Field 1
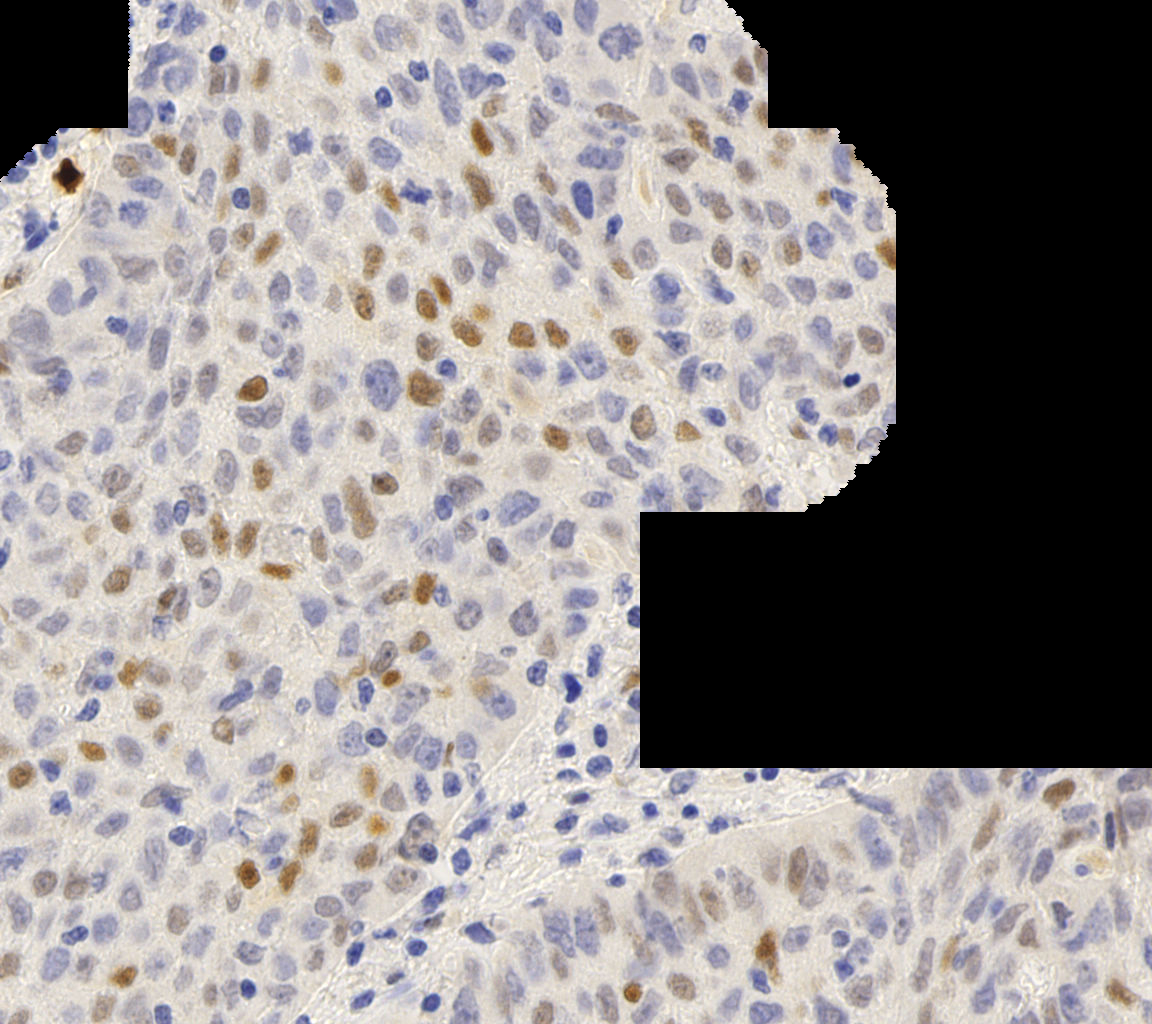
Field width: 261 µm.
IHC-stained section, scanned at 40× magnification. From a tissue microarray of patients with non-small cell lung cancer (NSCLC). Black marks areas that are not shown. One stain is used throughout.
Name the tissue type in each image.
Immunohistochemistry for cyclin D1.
Tumor tissue.
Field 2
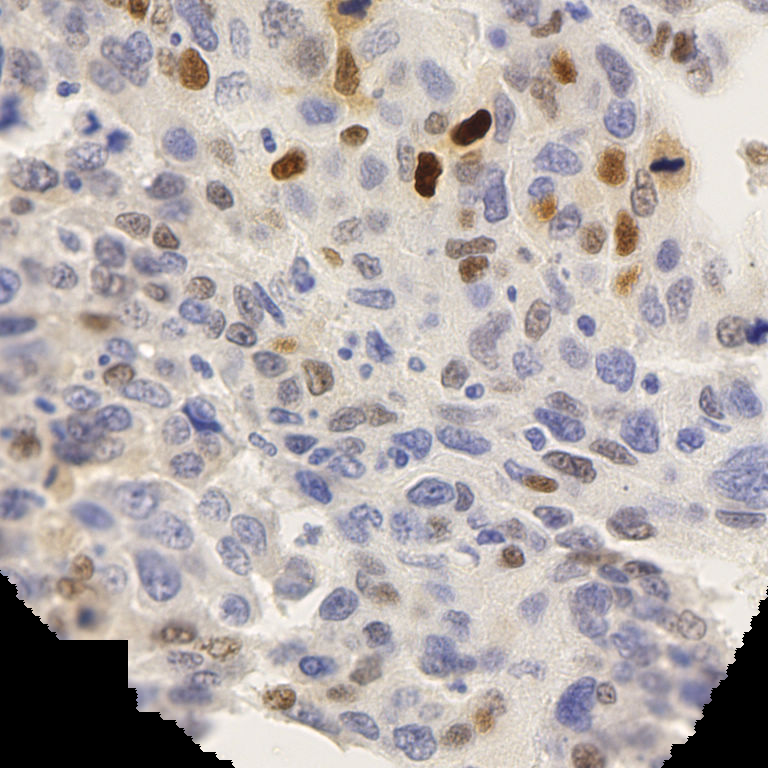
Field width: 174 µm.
Tumor tissue.
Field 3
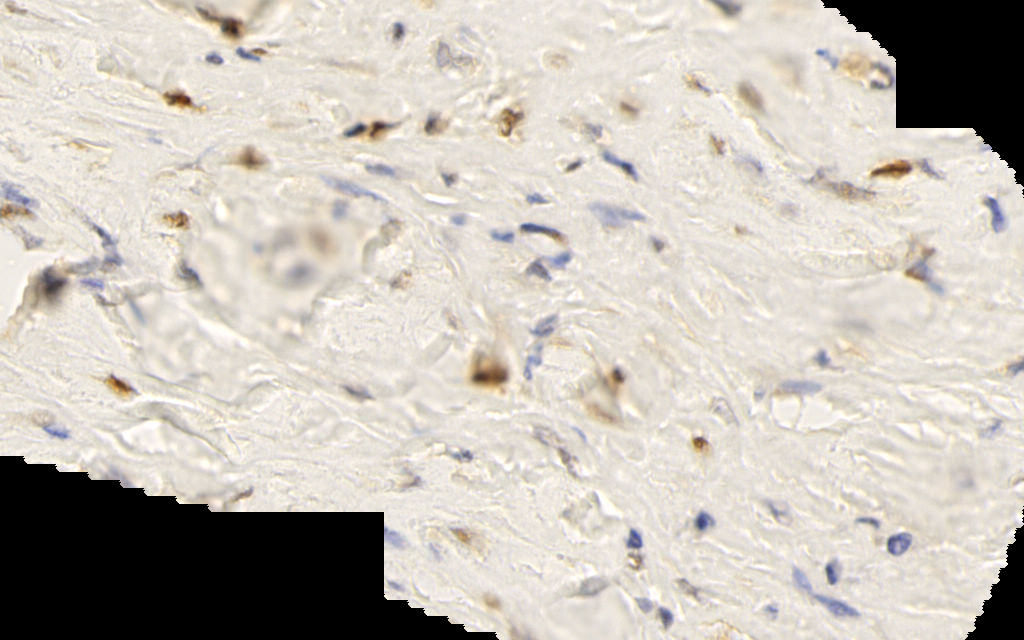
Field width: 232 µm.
Stroma.